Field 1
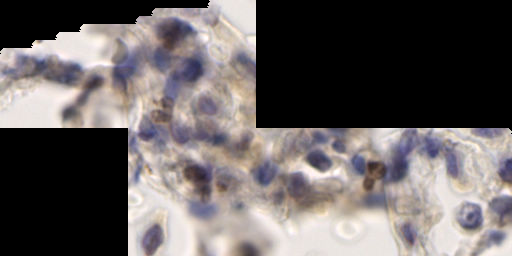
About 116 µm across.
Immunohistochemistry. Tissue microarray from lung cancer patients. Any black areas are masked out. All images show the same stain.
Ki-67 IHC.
The region was marked as alveoli.
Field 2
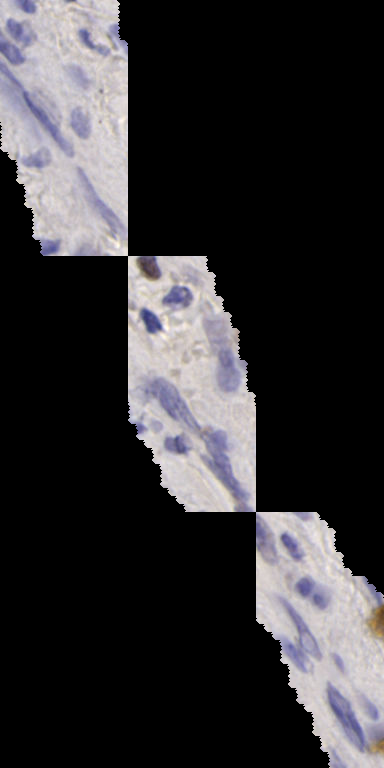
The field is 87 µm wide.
Tissue type: stromal tissue.